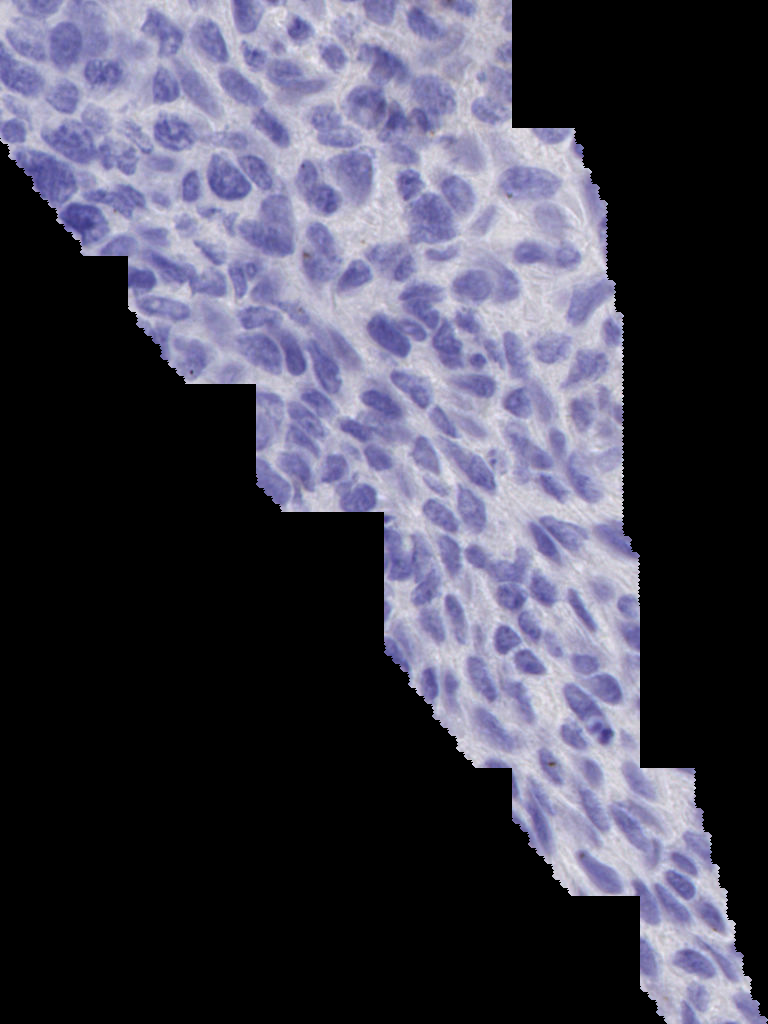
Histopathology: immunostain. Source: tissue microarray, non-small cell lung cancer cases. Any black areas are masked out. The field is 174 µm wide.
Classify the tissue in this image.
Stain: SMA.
Tumor tissue.